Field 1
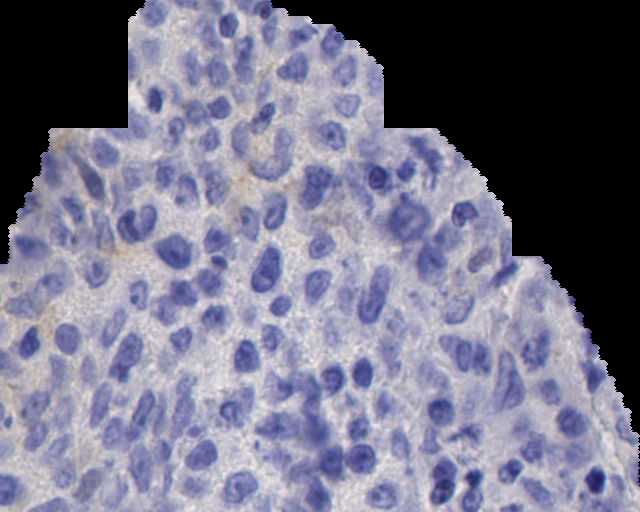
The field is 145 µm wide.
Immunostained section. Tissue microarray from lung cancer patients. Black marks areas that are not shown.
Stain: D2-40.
Predominantly tumor.
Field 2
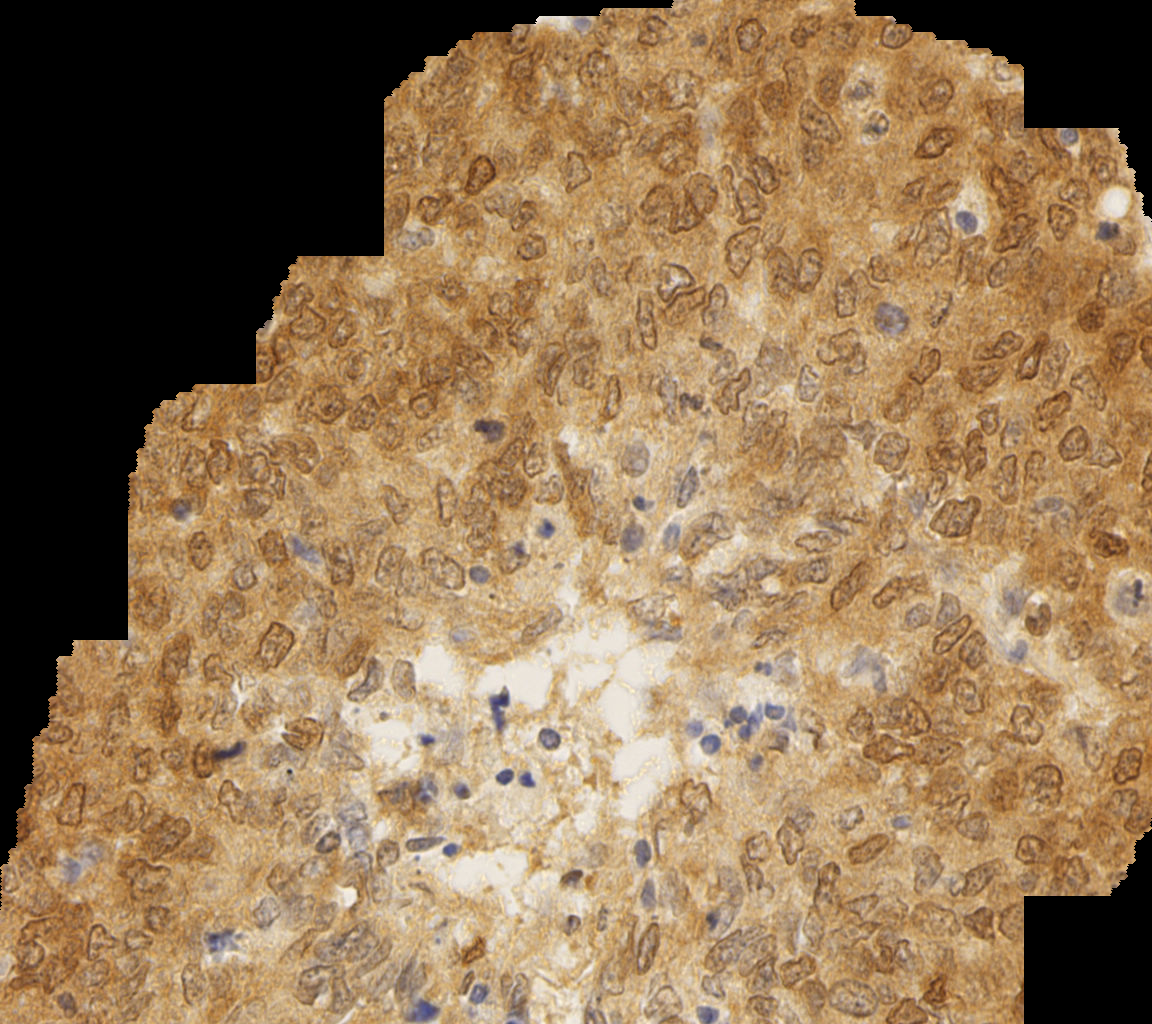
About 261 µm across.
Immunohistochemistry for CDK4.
The field consists mainly of tumor.